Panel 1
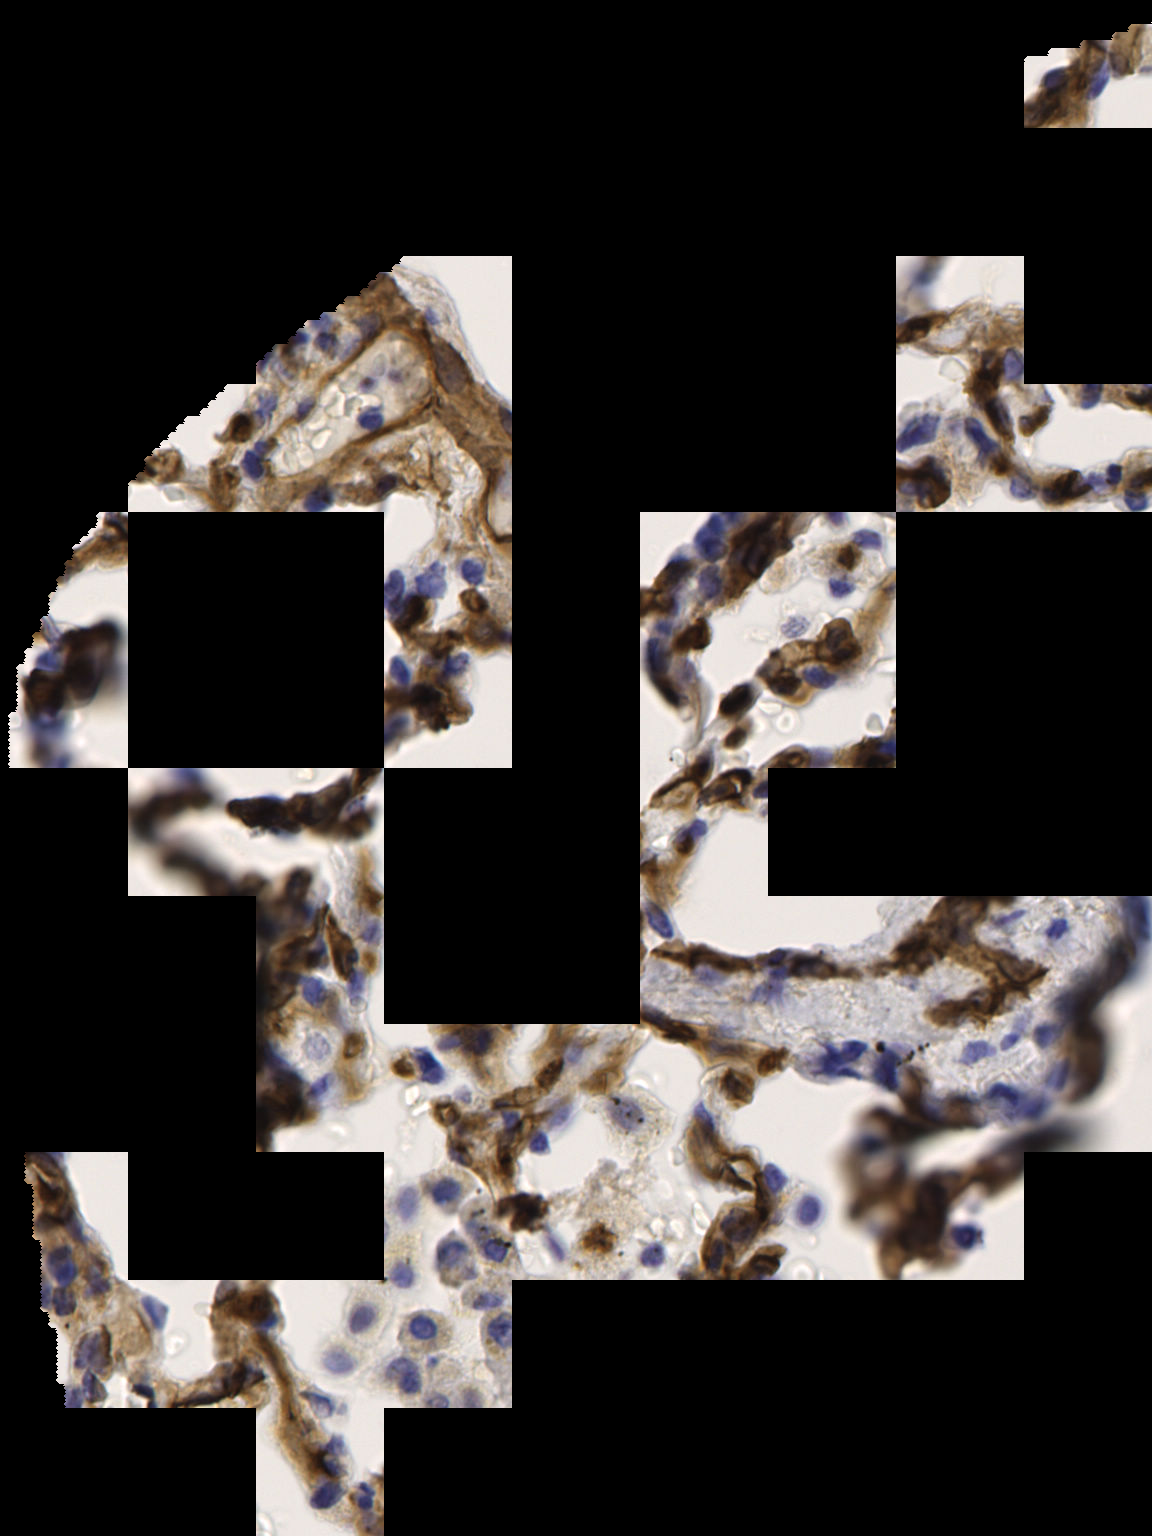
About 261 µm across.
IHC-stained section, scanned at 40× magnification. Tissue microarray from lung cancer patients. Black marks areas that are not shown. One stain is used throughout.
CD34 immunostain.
The field consists mainly of alveolar tissue.
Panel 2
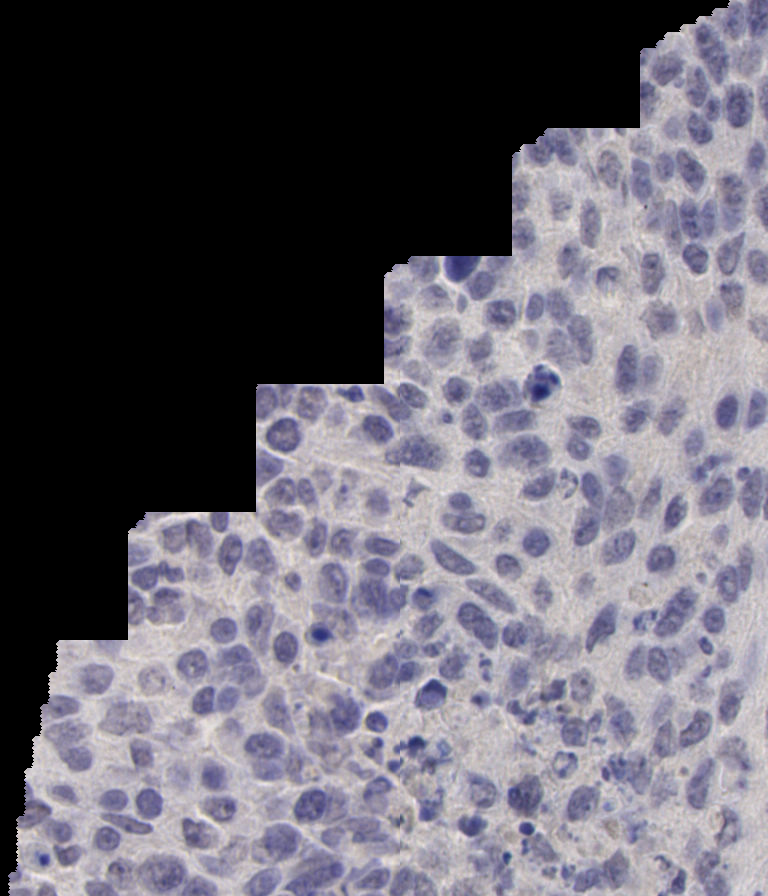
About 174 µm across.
Predominantly tumor tissue.